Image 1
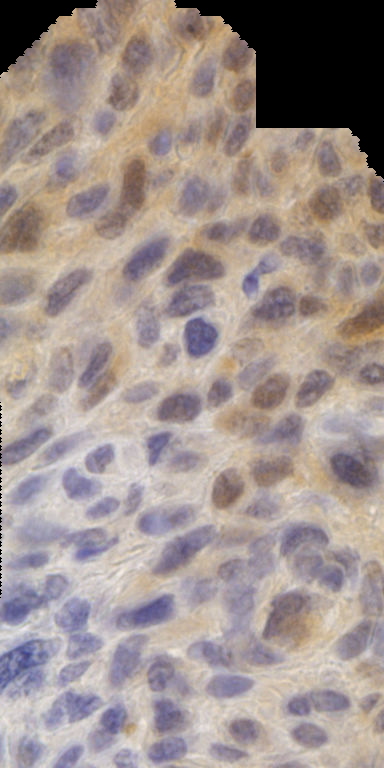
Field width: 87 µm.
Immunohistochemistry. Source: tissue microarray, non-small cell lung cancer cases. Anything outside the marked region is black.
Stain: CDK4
Tissue: tumor
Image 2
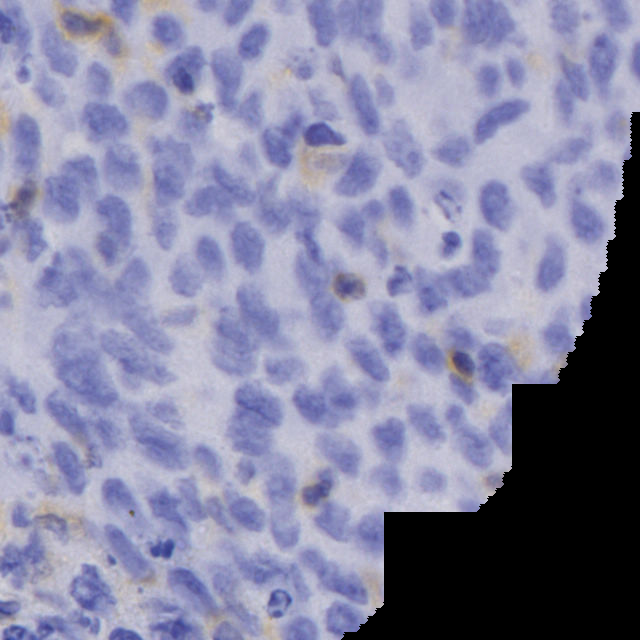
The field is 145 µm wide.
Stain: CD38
Tissue: tumor